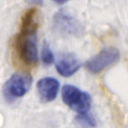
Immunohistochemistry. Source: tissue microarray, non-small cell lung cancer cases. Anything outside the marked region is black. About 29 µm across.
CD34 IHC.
This field shows alveoli.